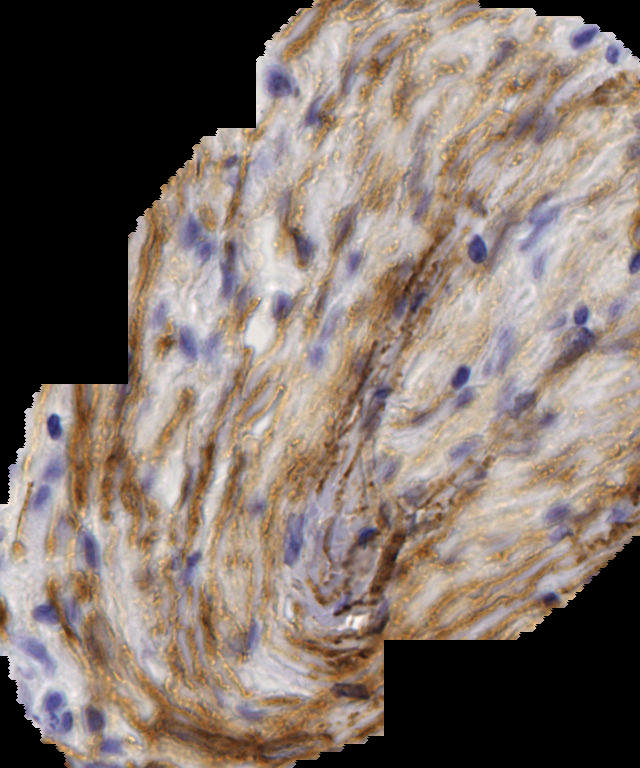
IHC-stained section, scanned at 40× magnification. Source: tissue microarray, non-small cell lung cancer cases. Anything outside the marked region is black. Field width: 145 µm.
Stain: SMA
Tissue: stroma